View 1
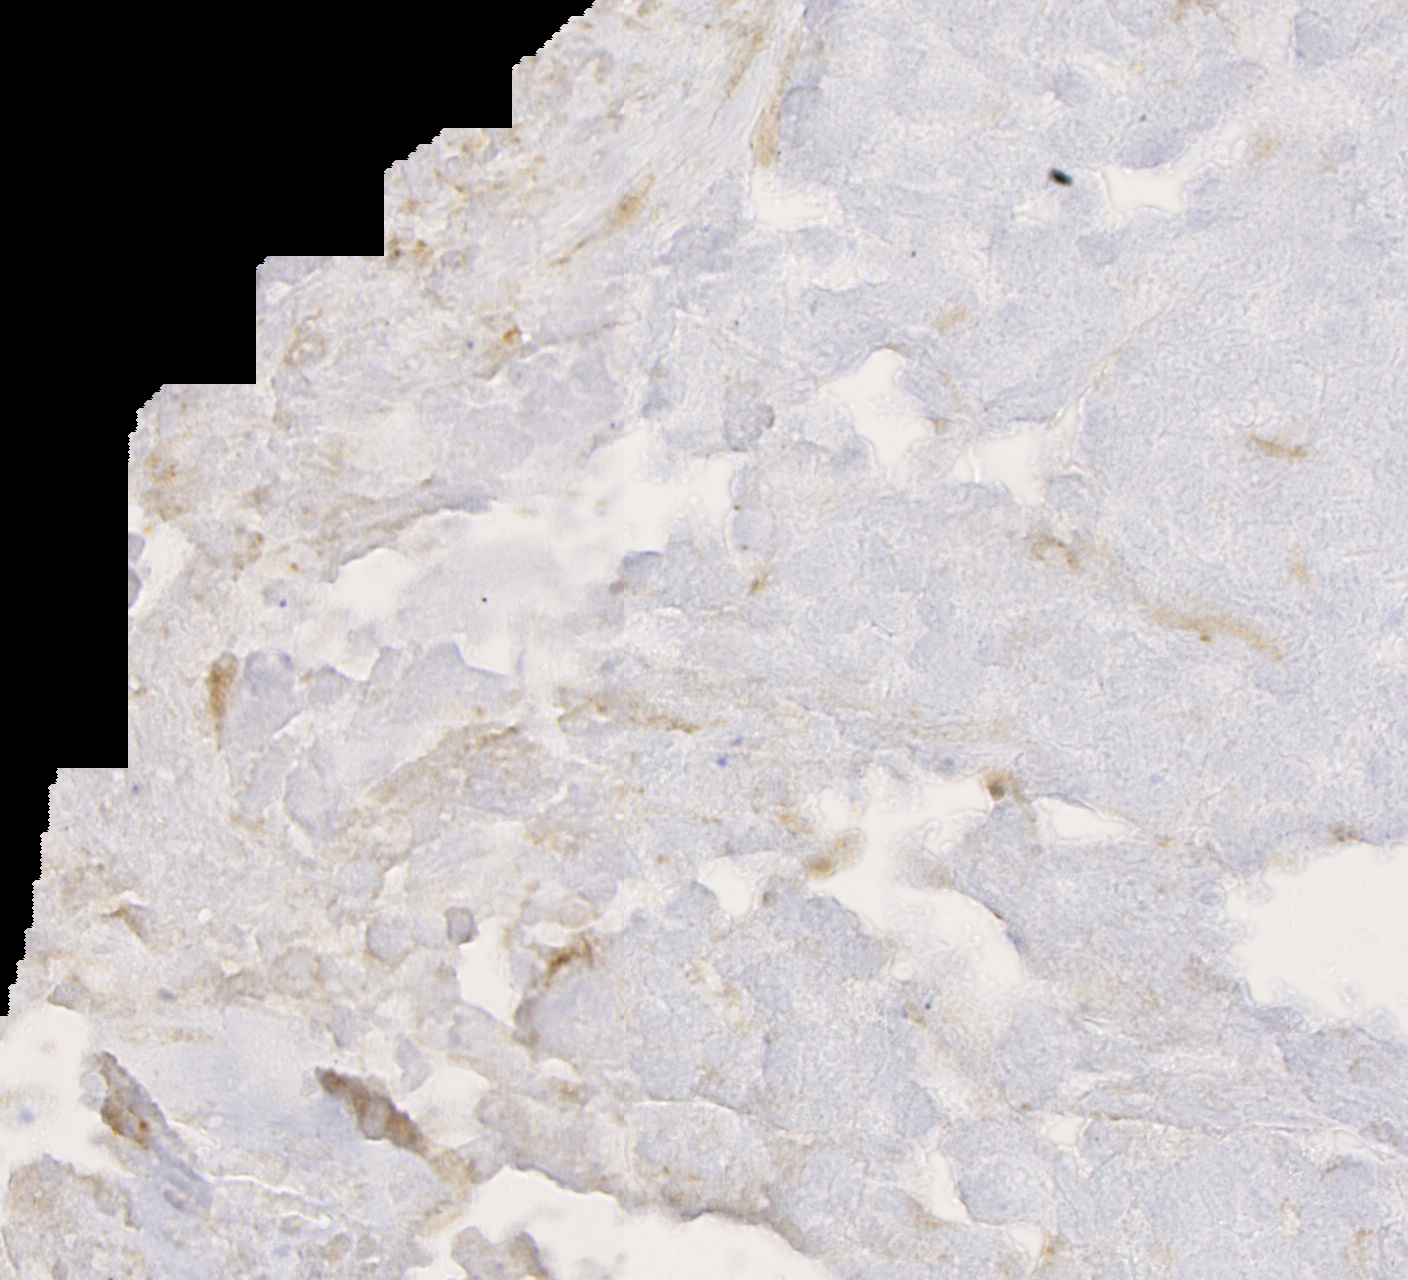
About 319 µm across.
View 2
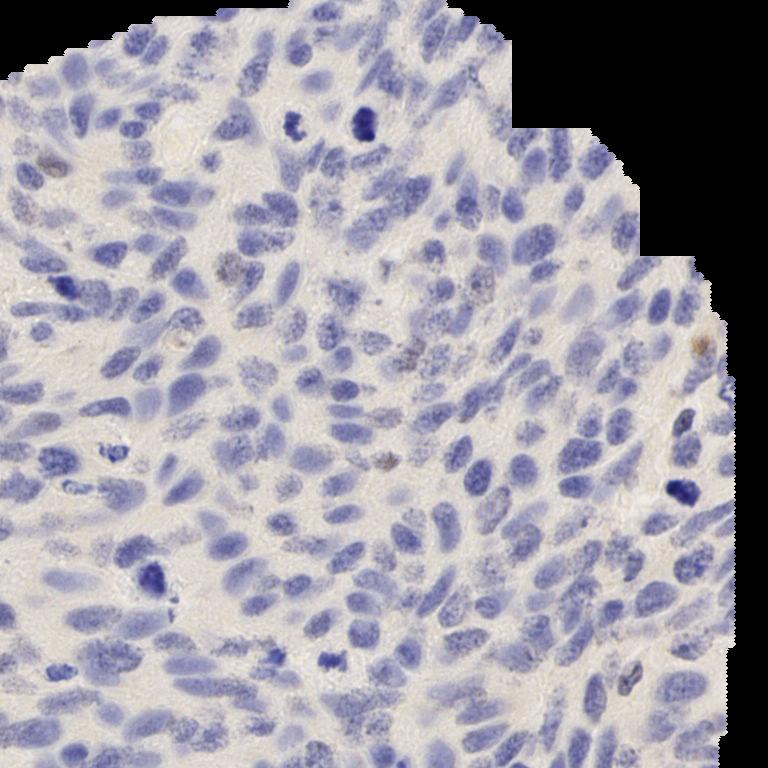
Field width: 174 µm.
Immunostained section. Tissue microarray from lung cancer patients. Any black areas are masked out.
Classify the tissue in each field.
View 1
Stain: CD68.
Necrosis.
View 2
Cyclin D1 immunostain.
Tumor tissue.